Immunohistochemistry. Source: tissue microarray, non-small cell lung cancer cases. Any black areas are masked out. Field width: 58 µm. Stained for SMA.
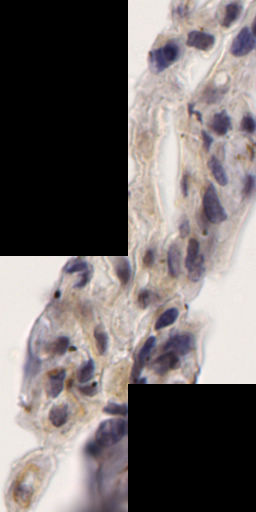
Tissue type: alveolar tissue.